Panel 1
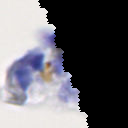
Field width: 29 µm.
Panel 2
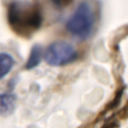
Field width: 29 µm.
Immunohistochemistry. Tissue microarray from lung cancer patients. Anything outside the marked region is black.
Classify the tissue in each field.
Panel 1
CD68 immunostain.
Alveolar tissue.
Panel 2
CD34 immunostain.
Alveolar tissue.